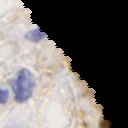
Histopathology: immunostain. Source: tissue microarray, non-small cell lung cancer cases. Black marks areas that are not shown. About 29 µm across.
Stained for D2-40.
{"tissue": "alveoli"}